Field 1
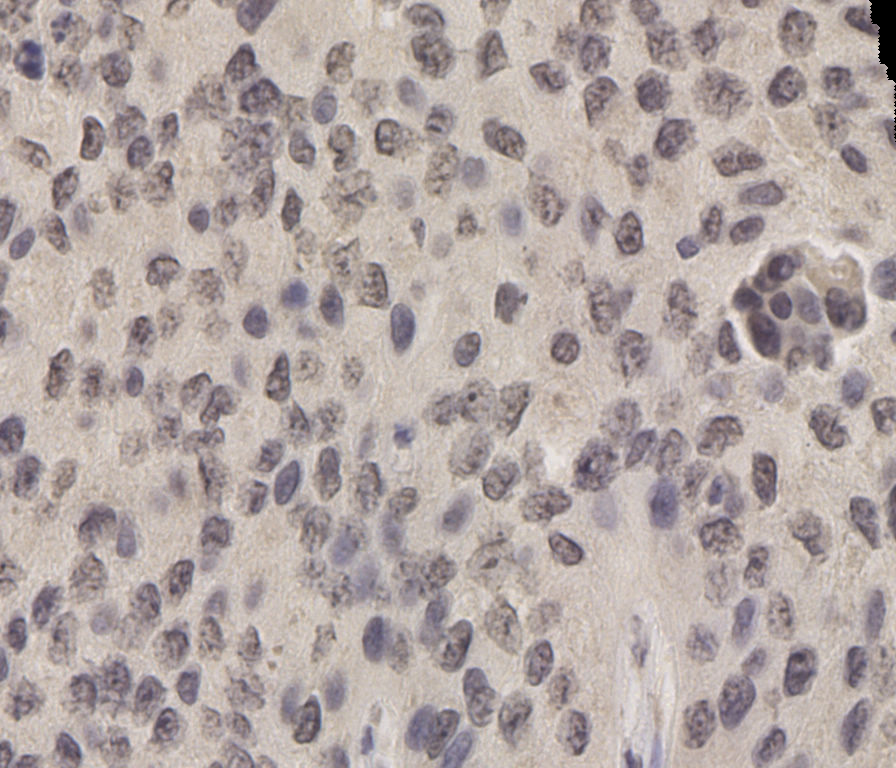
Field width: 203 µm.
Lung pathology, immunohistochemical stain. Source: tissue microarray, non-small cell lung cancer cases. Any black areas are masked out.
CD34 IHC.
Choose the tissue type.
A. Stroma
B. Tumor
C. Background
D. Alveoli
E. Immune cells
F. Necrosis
B. Tumor
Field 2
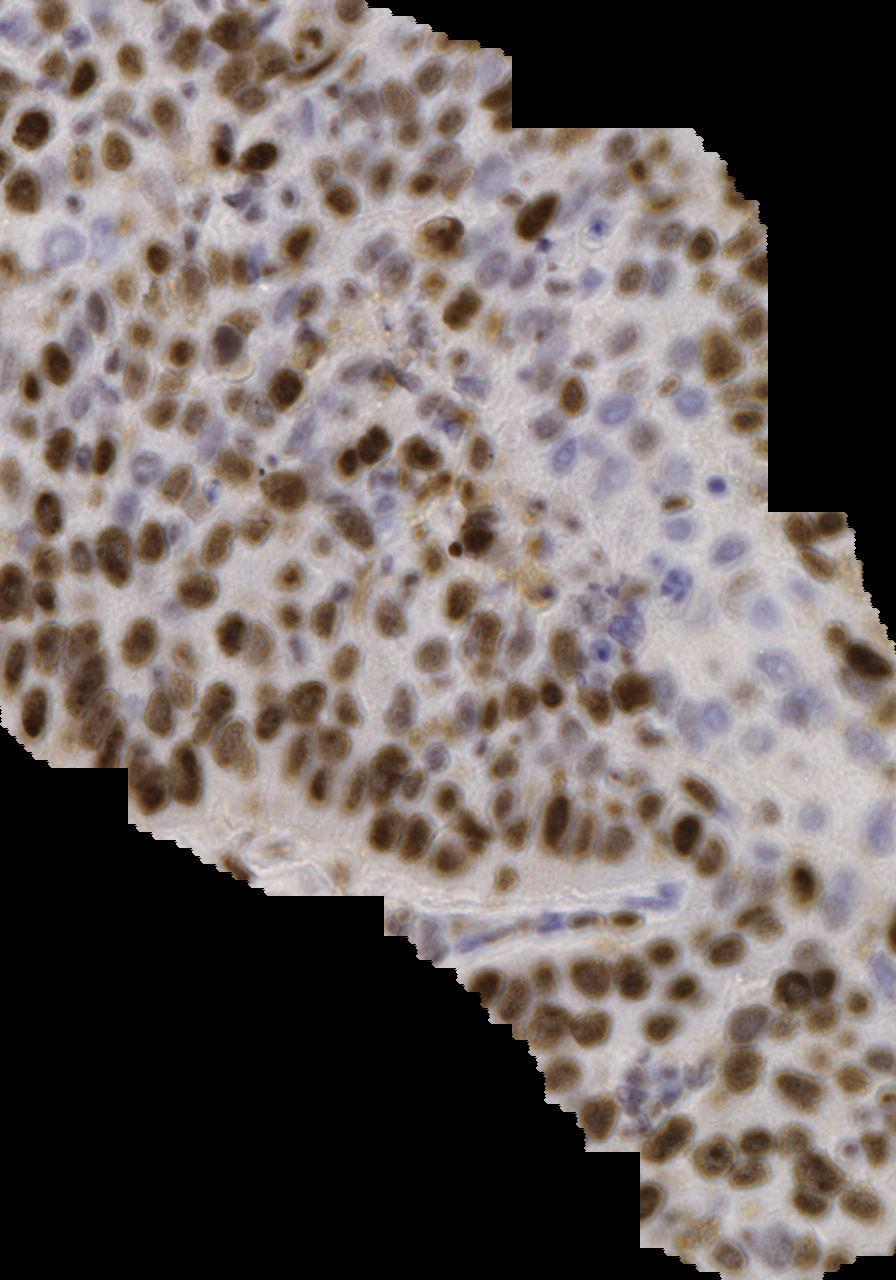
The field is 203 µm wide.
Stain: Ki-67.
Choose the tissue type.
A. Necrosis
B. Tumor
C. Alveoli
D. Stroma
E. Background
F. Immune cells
B. Tumor